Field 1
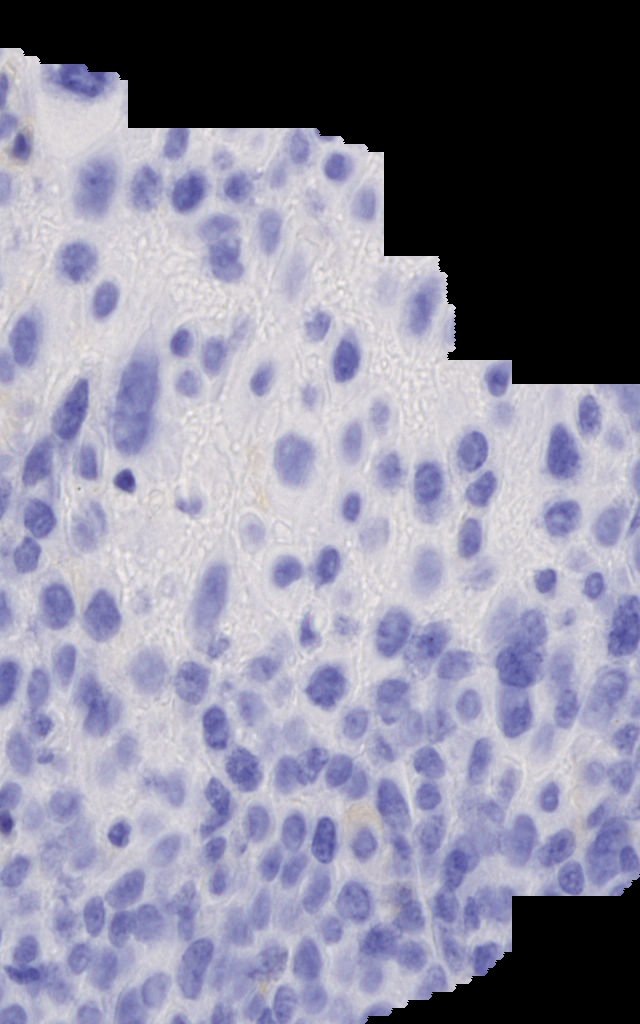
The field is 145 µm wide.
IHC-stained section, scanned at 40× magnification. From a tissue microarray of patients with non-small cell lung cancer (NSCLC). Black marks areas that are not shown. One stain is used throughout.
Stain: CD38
Tissue: tumor
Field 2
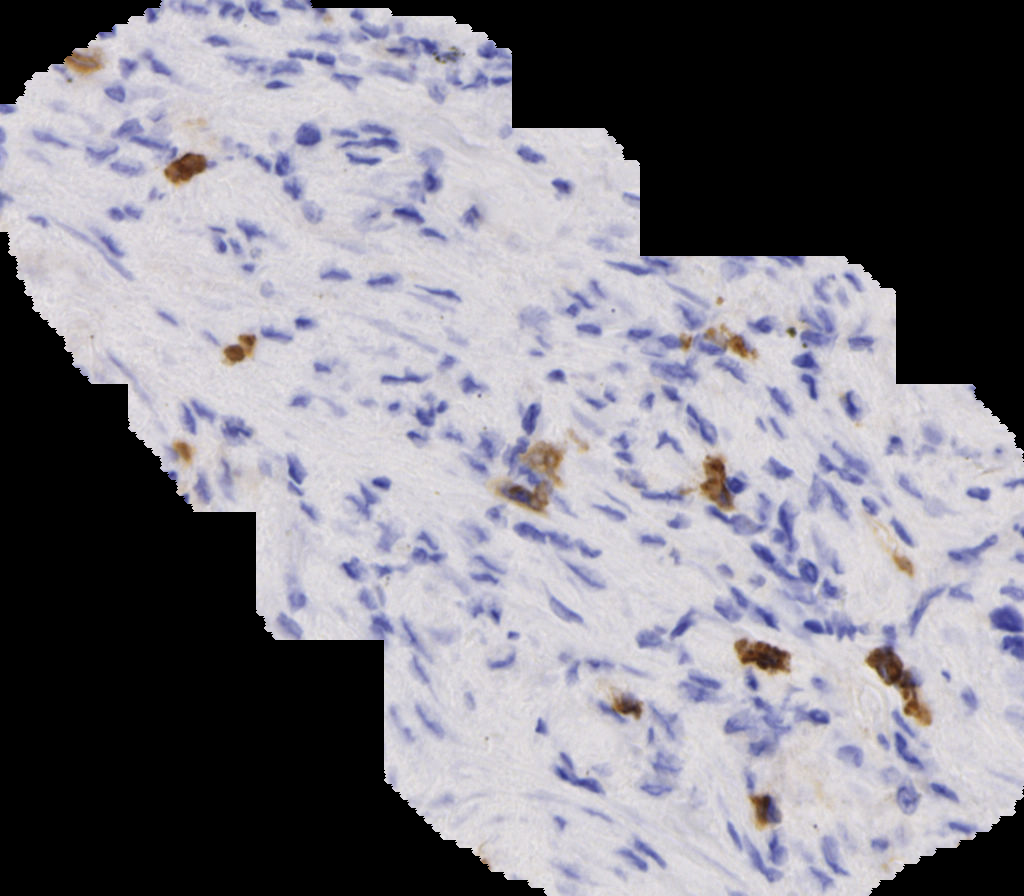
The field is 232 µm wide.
Tissue: stroma
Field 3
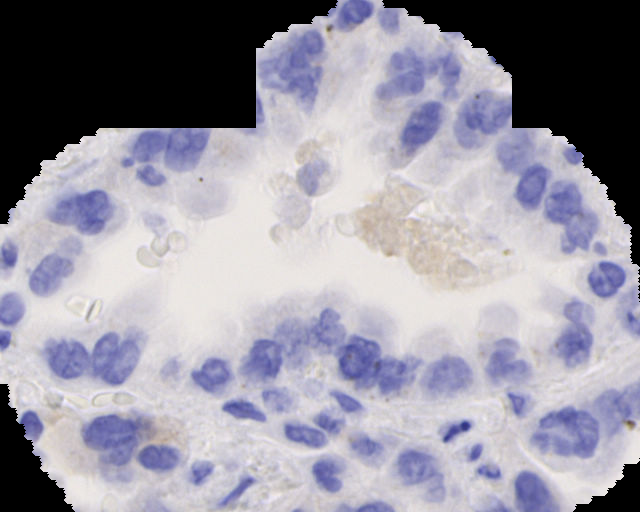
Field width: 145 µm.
Tissue: tumor